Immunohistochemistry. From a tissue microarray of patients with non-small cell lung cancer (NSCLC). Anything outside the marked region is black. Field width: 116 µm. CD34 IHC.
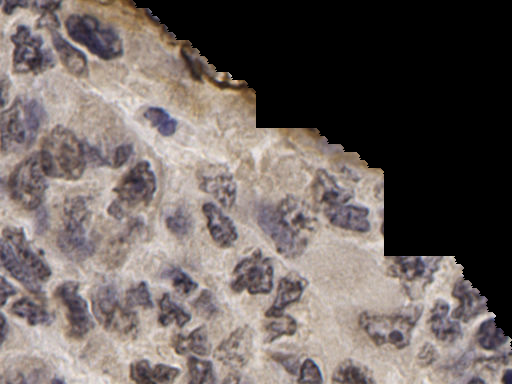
{"tissue": "tumor"}